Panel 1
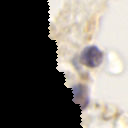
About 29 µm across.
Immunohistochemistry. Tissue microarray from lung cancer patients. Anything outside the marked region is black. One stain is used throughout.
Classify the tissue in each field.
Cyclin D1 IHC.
Alveolar tissue.
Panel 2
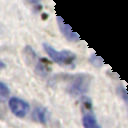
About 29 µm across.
Stroma.
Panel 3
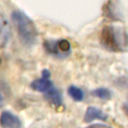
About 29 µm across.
Alveolar tissue.
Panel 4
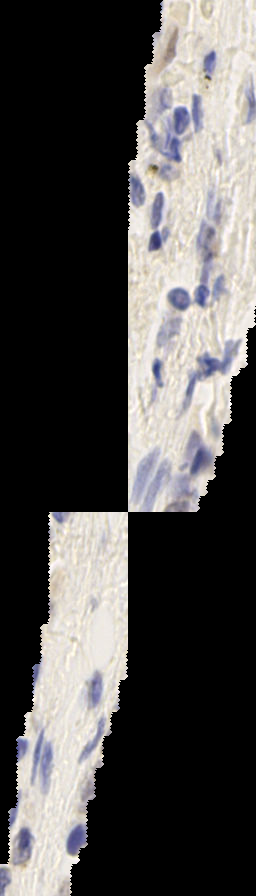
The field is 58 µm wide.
Stroma.